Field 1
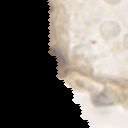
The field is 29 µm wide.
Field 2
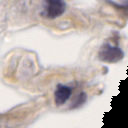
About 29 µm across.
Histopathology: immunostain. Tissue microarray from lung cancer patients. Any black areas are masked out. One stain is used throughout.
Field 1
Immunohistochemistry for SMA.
{"tissue": "alveoli"}
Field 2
{"tissue": "alveoli"}